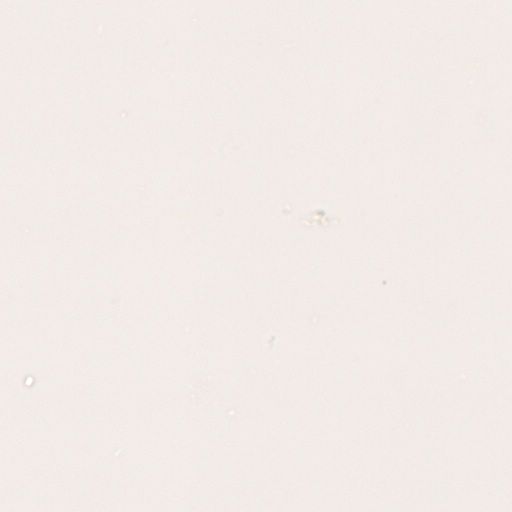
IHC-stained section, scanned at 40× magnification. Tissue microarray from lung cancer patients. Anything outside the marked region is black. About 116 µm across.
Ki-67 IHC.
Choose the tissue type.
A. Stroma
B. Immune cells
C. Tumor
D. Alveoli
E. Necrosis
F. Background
F. Background